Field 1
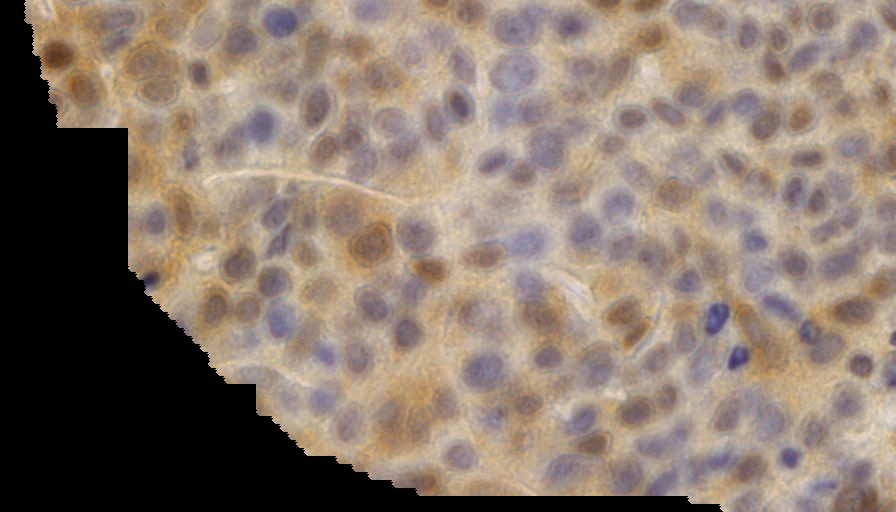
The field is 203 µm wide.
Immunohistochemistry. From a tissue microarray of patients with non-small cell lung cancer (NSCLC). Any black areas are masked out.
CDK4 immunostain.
This field shows tumor cells.
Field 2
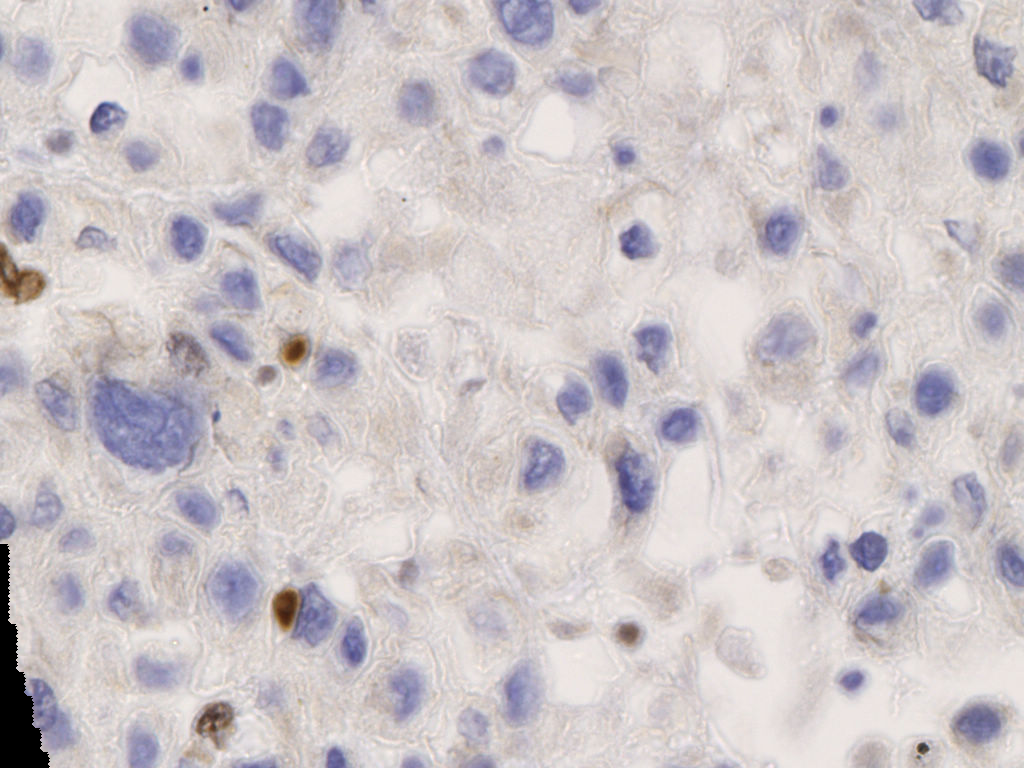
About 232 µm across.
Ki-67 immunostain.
The region was marked as tumor cells.